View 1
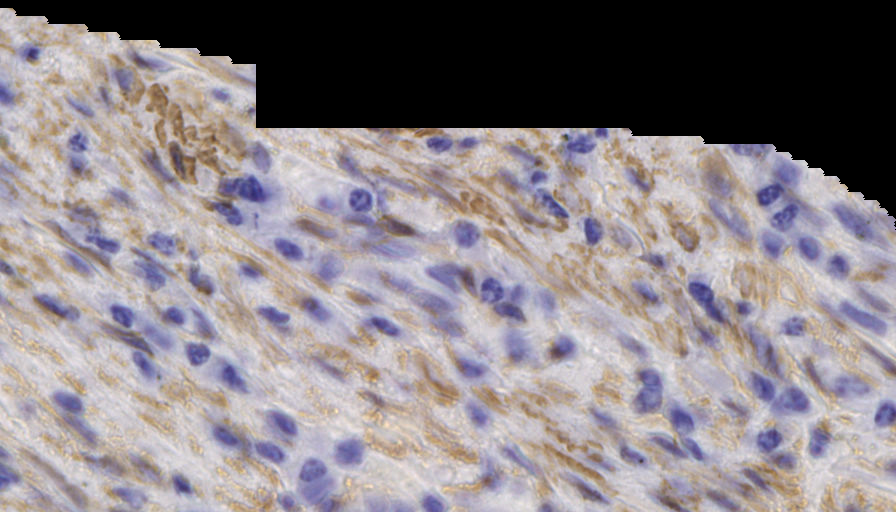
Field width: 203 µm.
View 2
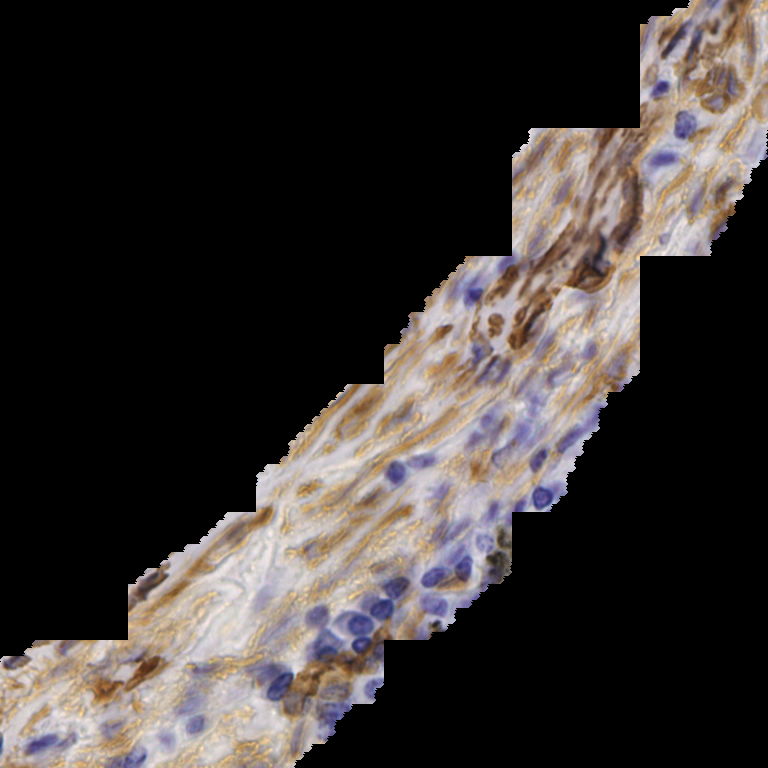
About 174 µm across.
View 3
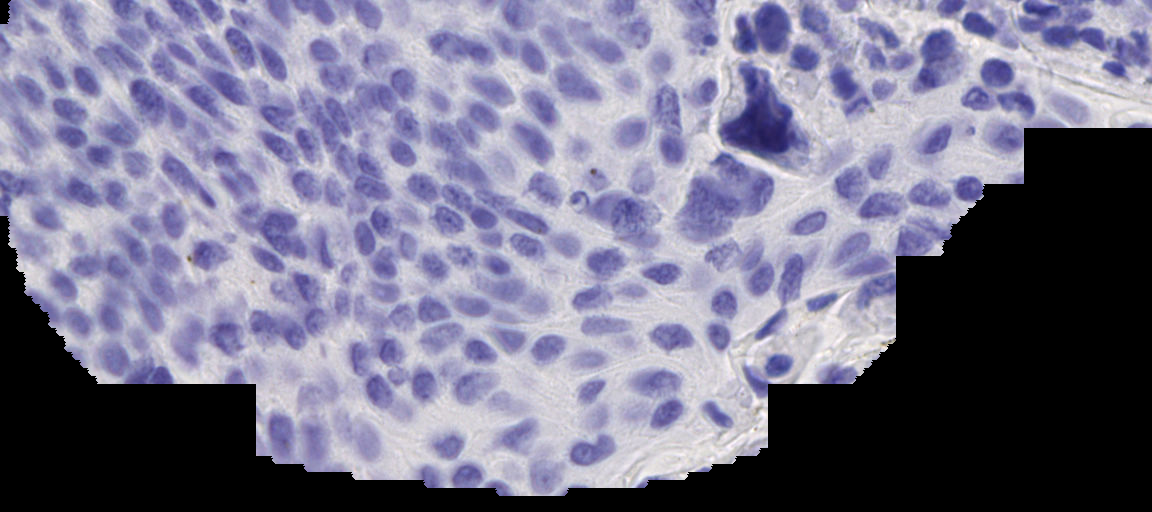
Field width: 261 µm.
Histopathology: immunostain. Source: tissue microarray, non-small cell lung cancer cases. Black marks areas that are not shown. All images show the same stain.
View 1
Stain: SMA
Tissue: stroma
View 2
Tissue: stroma
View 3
Tissue: tumor